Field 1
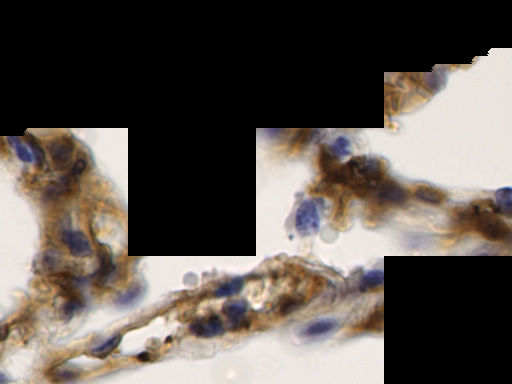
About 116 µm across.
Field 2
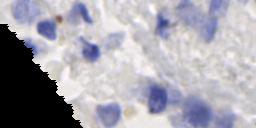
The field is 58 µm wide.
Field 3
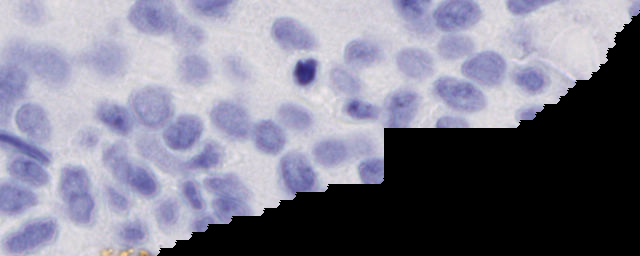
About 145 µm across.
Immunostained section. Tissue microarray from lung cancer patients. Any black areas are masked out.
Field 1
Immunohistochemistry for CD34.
This field shows alveolar tissue.
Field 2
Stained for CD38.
This field shows alveolar tissue.
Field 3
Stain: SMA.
Tissue type: tumor tissue.